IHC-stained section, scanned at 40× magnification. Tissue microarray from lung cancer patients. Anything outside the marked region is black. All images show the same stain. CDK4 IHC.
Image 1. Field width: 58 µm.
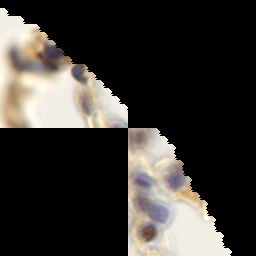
This field shows alveolar tissue.
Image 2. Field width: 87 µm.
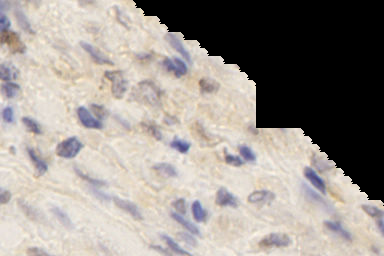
The region was marked as stromal tissue.
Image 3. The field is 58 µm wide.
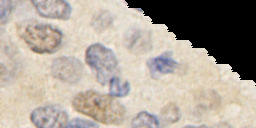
This field shows tumor cells.
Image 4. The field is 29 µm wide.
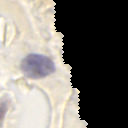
The region was marked as alveolar tissue.